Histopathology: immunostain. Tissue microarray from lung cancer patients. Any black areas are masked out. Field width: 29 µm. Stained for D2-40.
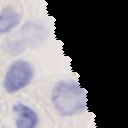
The region was marked as alveolar tissue.